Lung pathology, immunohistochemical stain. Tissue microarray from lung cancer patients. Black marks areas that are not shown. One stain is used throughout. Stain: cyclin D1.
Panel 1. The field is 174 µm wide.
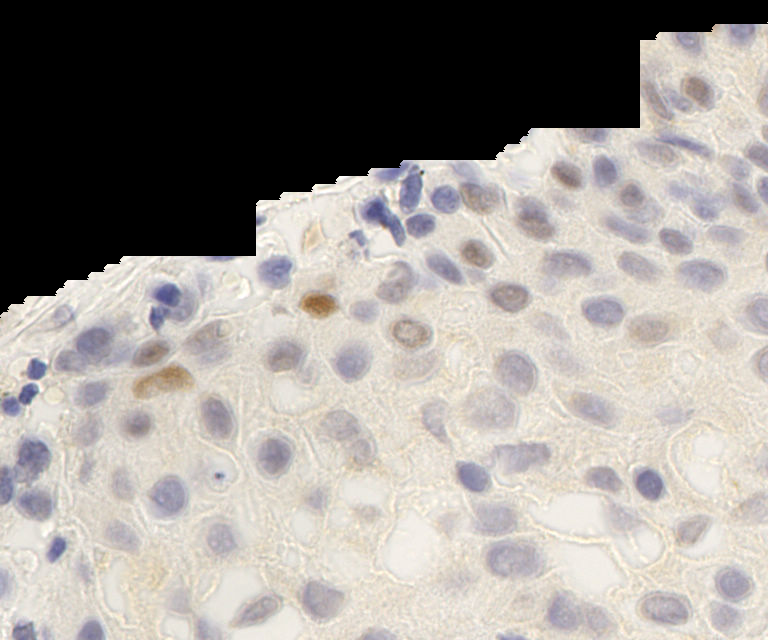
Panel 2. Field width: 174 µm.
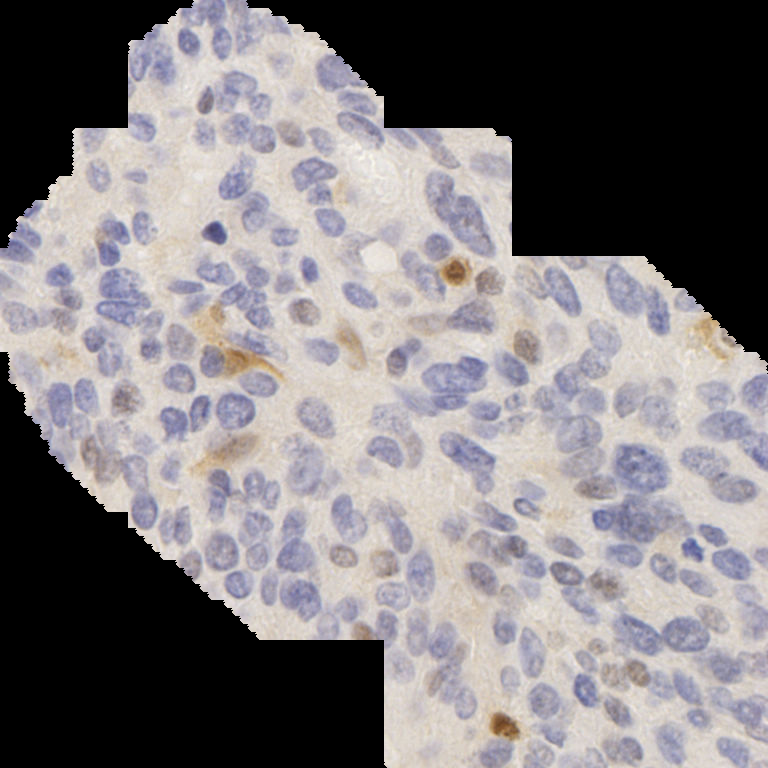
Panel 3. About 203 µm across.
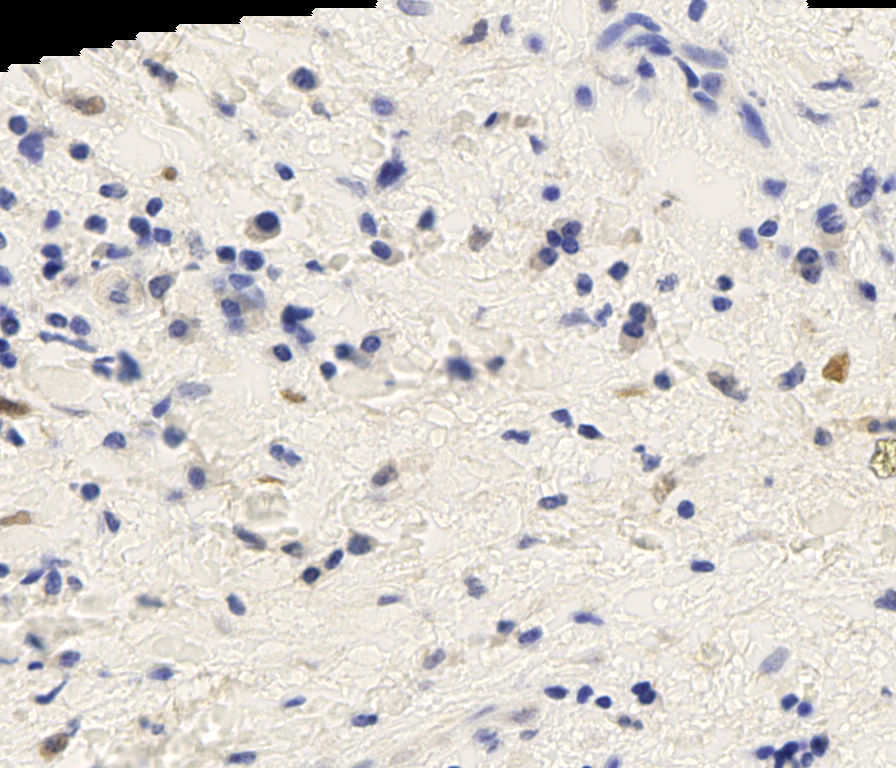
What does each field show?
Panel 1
Tumor.
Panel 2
Tumor.
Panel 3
Stromal tissue.